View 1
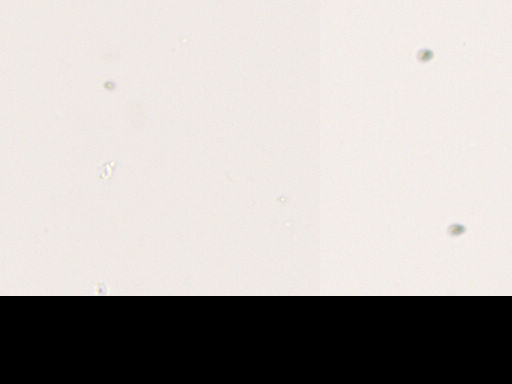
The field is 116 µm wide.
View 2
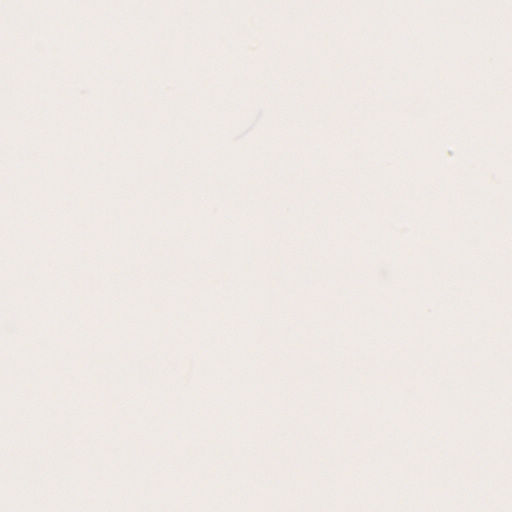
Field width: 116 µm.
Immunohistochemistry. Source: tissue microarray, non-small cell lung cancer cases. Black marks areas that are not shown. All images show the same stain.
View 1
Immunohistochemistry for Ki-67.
Labeled "background".
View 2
Labeled "background".